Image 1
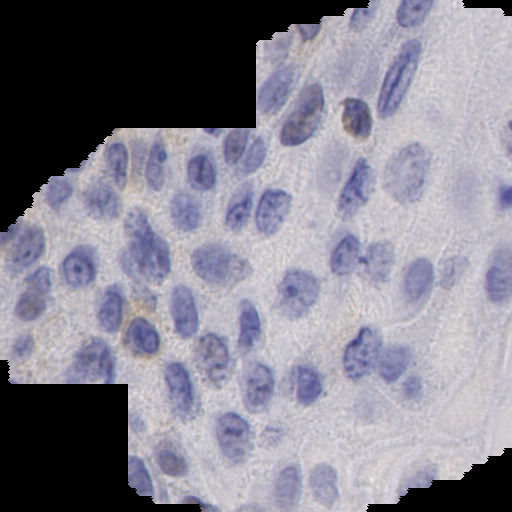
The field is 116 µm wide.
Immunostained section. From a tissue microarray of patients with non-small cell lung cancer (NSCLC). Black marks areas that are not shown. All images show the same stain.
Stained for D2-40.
Predominantly tumor tissue.
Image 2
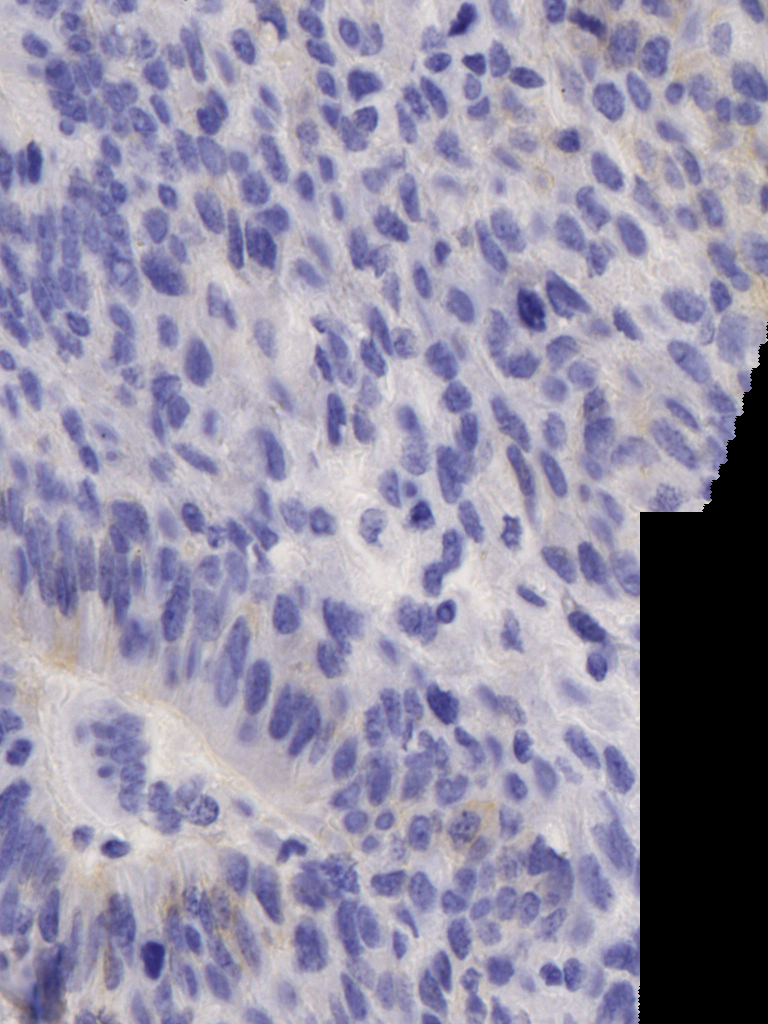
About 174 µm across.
Tumor tissue.
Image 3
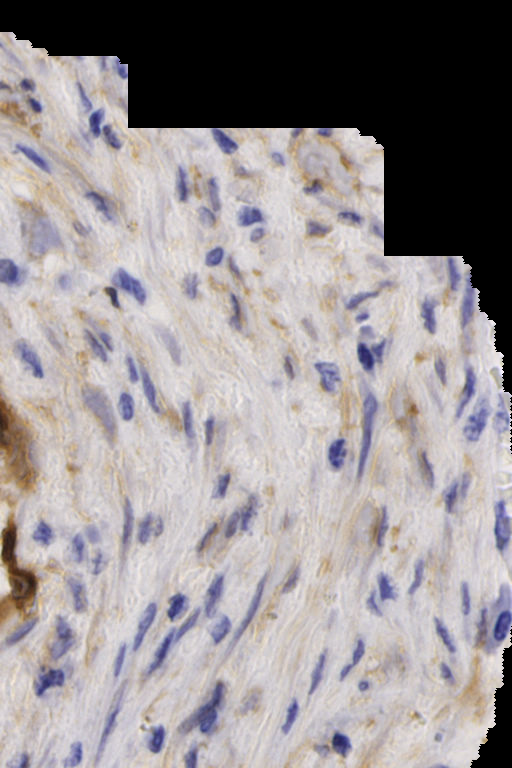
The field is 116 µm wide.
Tissue type: stromal tissue.
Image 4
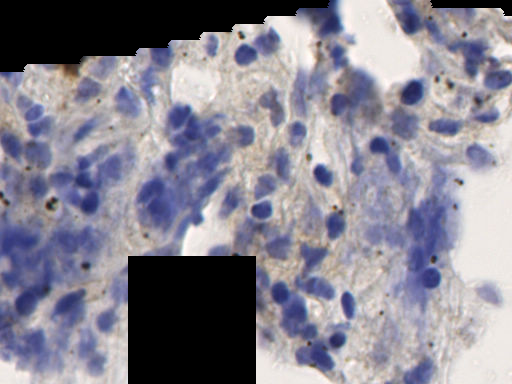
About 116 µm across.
This field shows alveoli.
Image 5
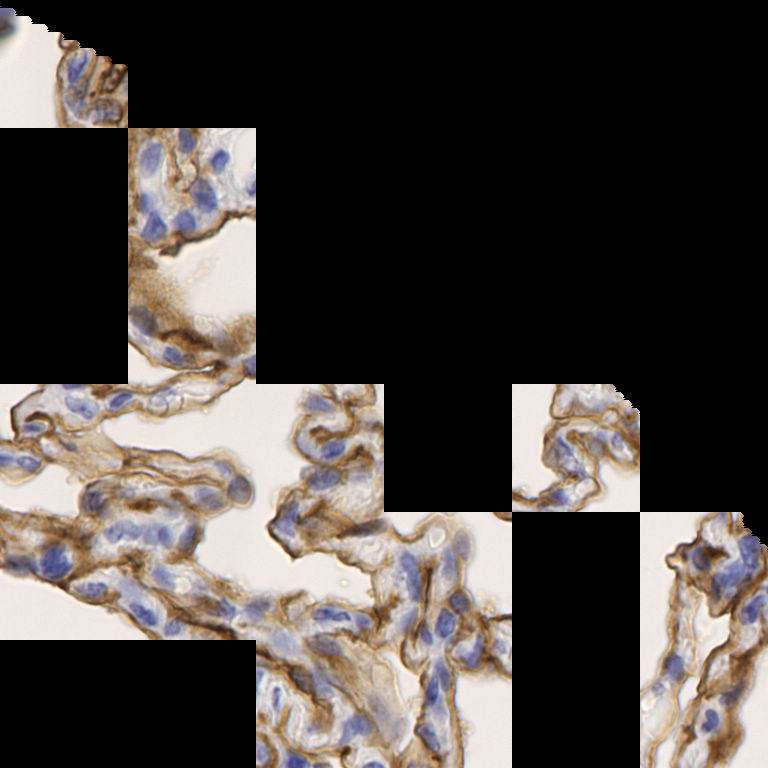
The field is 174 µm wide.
Alveoli.
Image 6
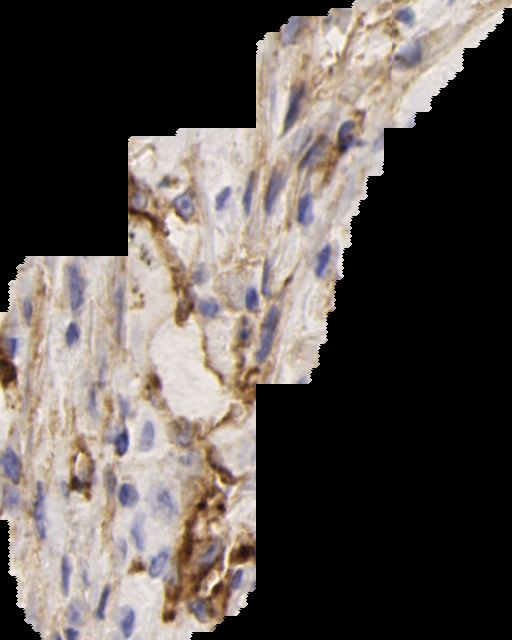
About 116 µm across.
The field consists mainly of stromal tissue.